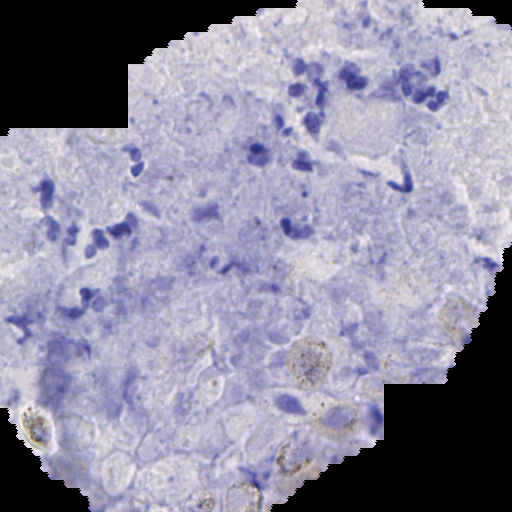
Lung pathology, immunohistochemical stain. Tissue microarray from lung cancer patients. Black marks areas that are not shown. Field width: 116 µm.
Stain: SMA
Tissue: necrosis